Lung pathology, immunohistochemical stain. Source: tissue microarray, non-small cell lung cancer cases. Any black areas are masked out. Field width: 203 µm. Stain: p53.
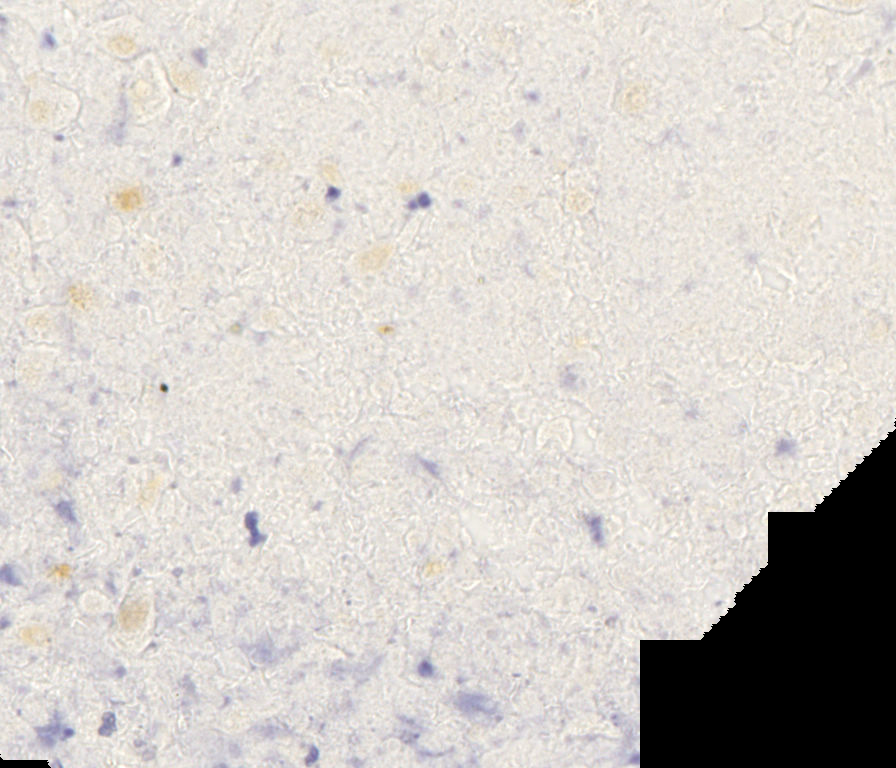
The region was marked as necrotic tissue.